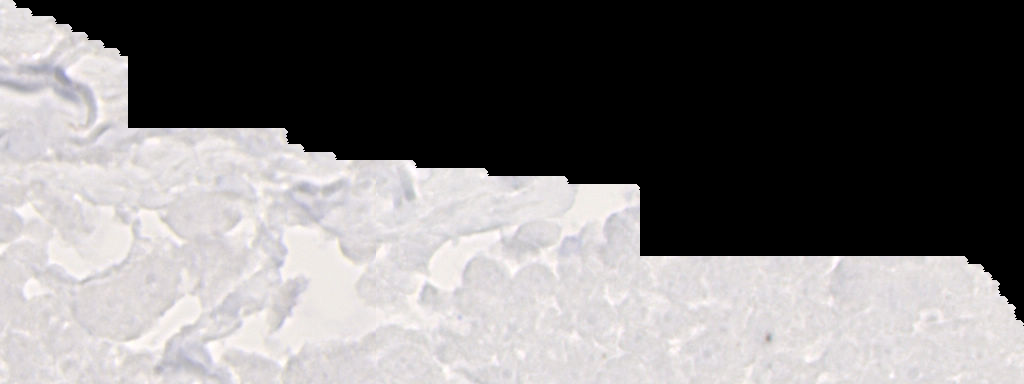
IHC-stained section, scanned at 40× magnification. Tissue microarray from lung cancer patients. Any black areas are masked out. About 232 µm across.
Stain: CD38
Tissue: necrosis